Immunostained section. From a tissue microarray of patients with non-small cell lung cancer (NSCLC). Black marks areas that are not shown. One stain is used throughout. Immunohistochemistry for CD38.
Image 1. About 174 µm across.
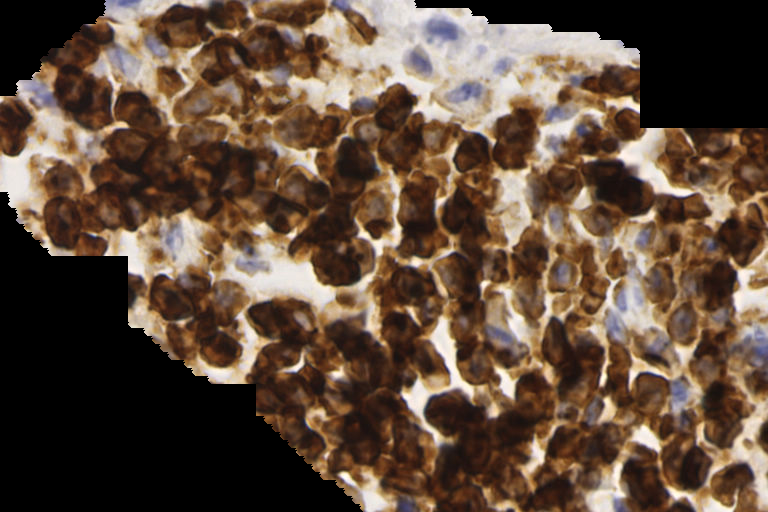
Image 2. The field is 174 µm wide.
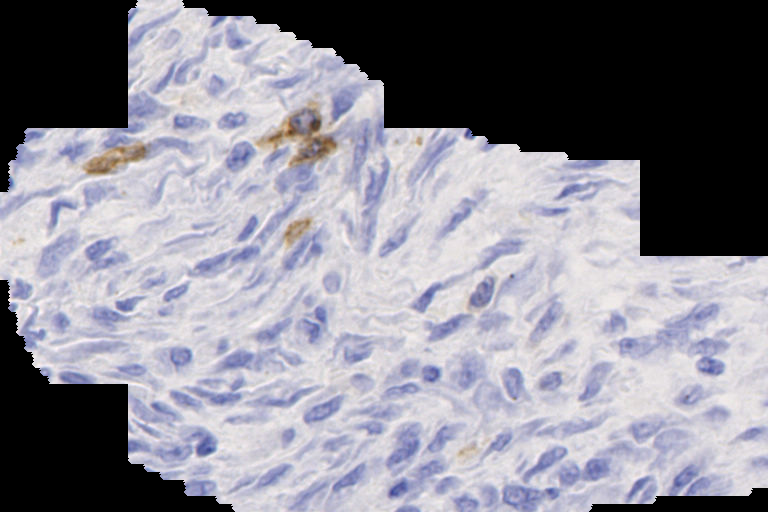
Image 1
Predominantly immune cells.
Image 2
The field consists mainly of stromal tissue.